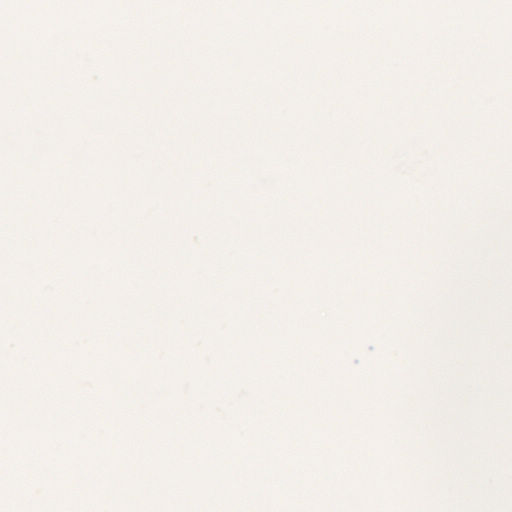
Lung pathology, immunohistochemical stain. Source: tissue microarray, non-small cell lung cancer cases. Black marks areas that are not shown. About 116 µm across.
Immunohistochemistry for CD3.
Tissue type: background.